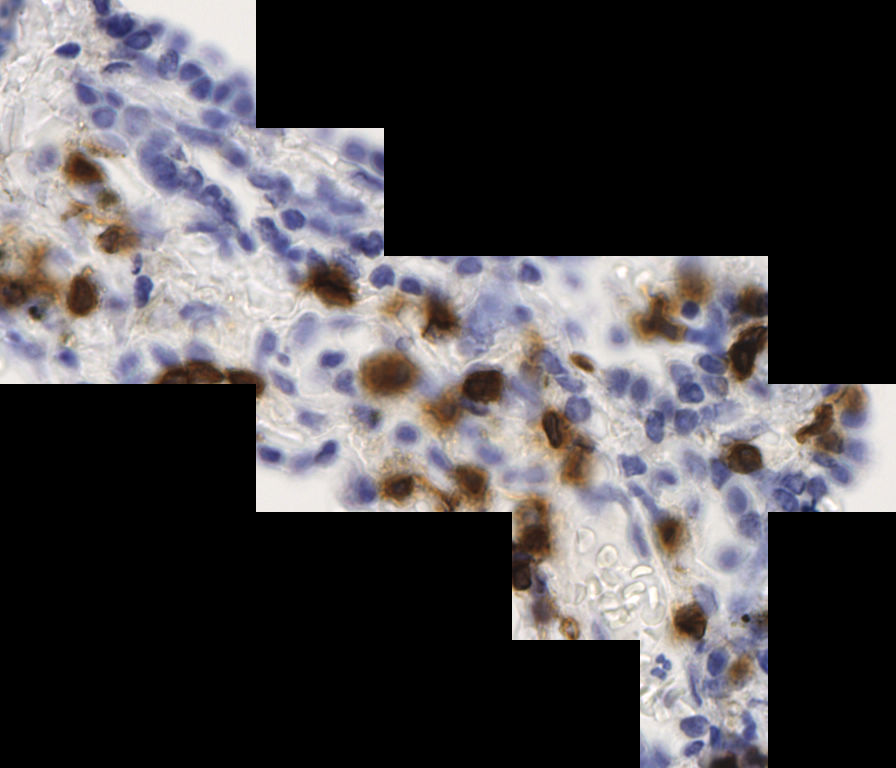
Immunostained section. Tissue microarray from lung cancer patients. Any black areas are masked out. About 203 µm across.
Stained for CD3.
Tissue type: alveolar tissue.